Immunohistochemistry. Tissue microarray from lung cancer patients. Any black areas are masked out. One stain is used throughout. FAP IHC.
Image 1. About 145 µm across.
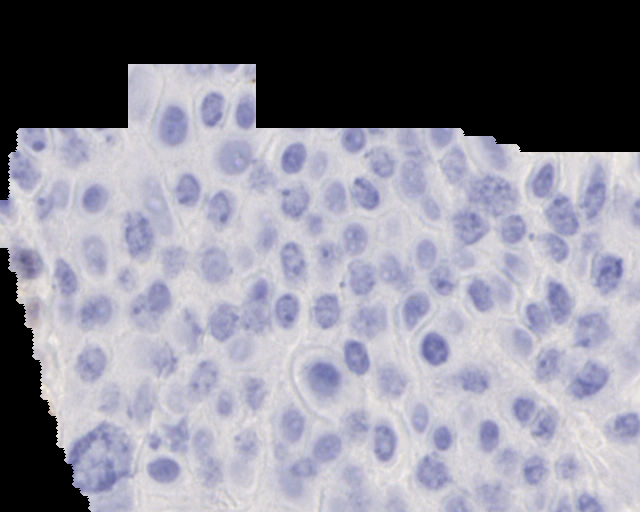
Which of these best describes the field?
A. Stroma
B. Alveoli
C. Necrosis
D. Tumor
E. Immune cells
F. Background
D. Tumor
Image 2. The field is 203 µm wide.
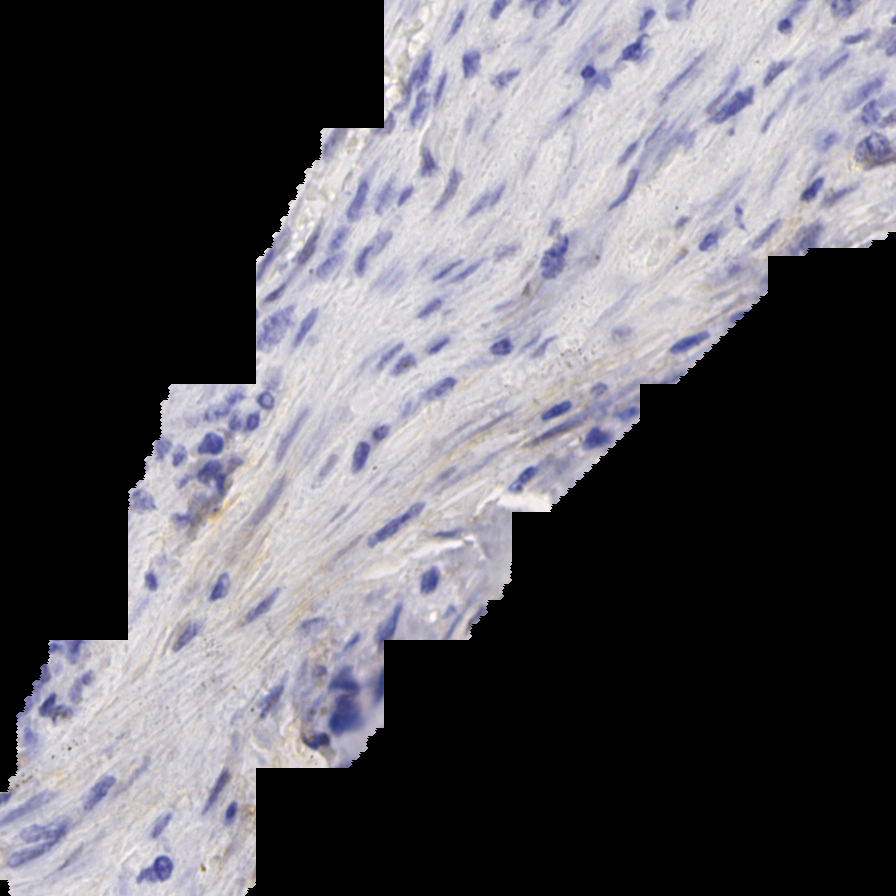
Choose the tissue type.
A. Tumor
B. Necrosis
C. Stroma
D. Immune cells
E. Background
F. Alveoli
C. Stroma